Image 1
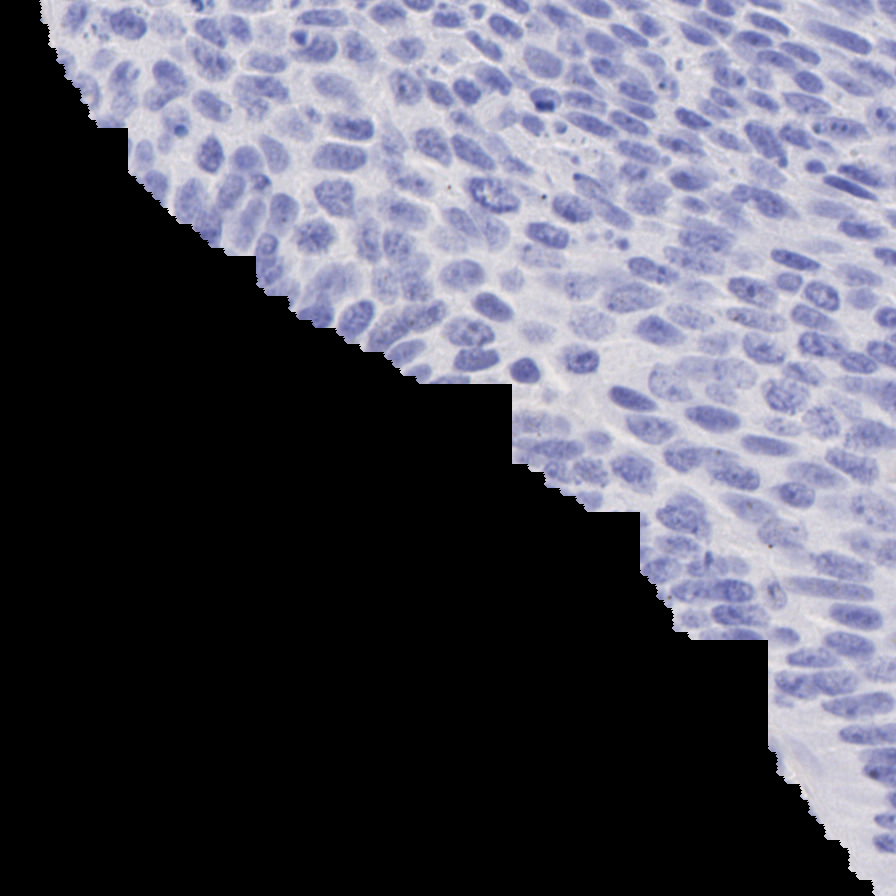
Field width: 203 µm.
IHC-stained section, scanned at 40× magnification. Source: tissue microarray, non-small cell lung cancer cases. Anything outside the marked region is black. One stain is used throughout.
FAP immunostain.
The field consists mainly of tumor tissue.
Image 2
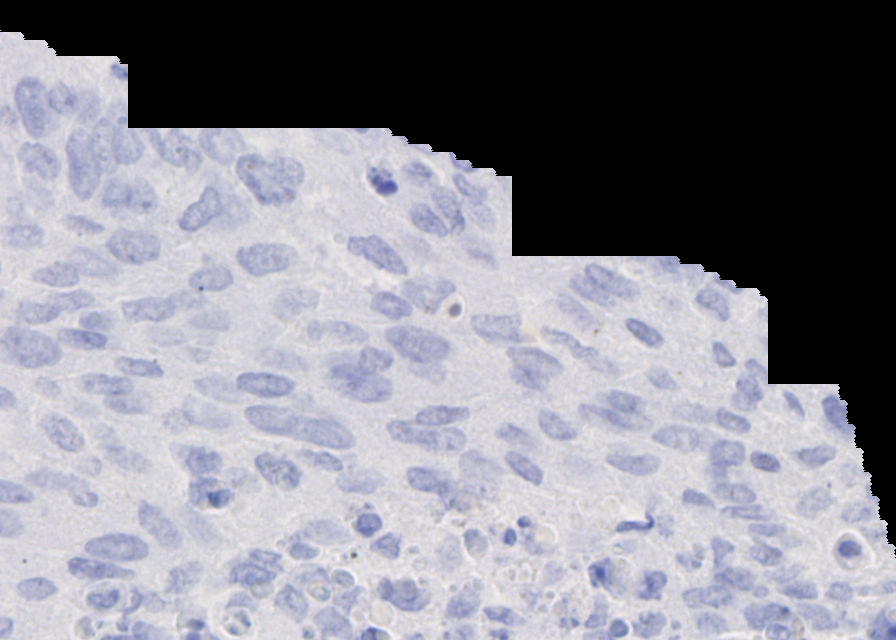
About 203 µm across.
The field consists mainly of tumor tissue.